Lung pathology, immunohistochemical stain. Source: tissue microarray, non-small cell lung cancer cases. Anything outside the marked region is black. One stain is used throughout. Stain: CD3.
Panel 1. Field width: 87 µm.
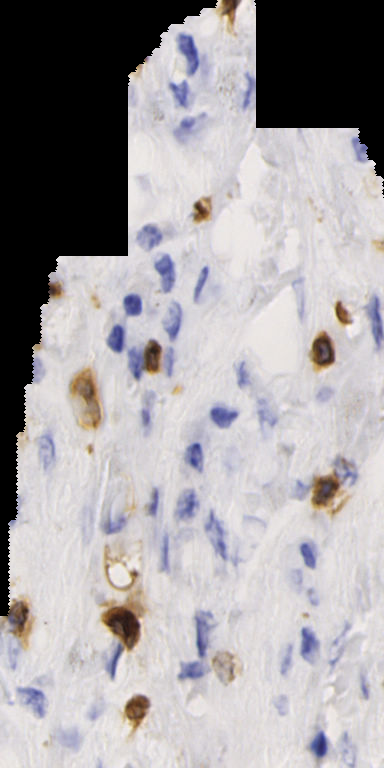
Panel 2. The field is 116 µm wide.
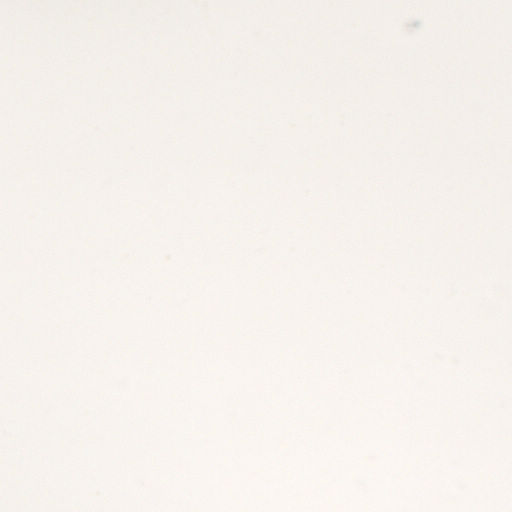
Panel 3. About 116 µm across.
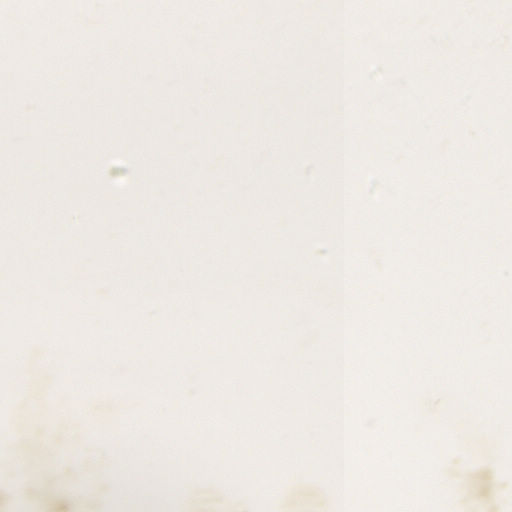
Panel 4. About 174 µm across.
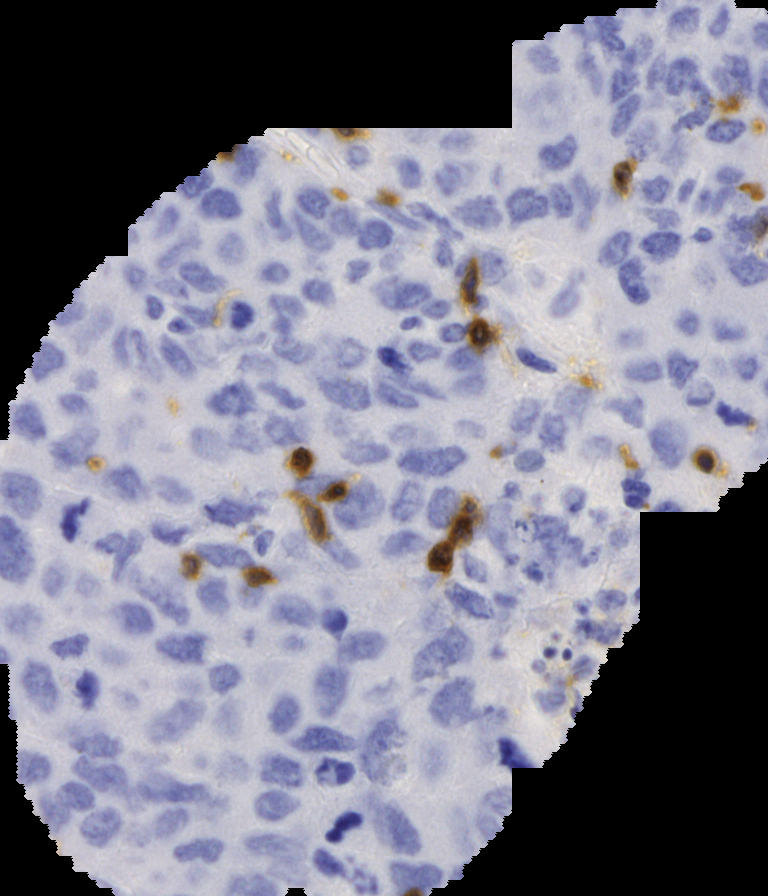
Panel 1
This field shows stroma.
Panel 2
Labeled "background".
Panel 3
Background.
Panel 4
The field consists mainly of tumor tissue.